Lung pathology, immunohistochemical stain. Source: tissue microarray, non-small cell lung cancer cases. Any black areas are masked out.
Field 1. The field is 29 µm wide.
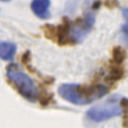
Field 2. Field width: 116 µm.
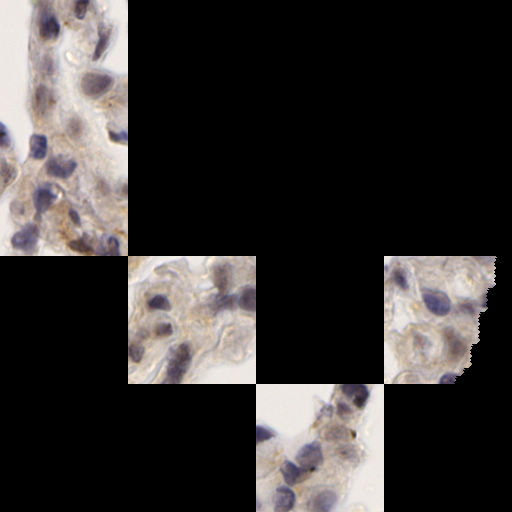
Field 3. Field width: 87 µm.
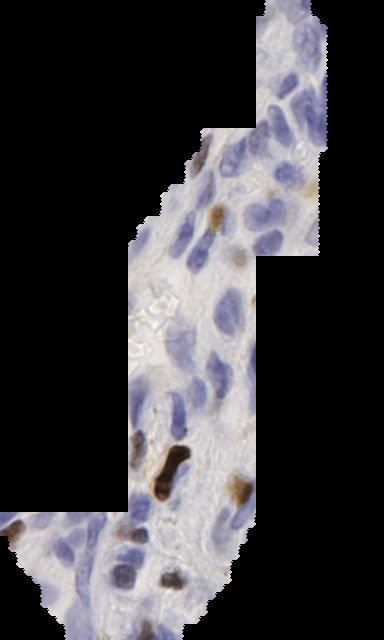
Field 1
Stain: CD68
Tissue: alveoli
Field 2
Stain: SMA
Tissue: alveoli
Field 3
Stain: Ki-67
Tissue: stroma